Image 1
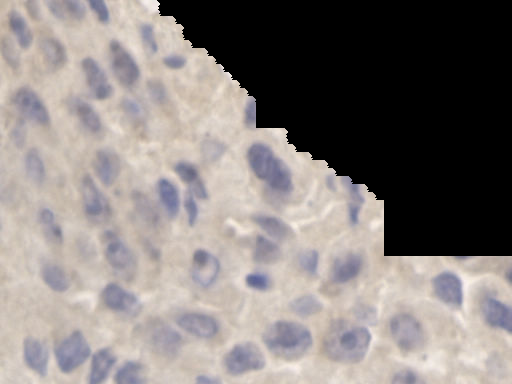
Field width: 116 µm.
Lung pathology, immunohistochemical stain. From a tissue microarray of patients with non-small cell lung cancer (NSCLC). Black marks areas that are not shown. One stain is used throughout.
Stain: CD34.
{"tissue": "tumor"}
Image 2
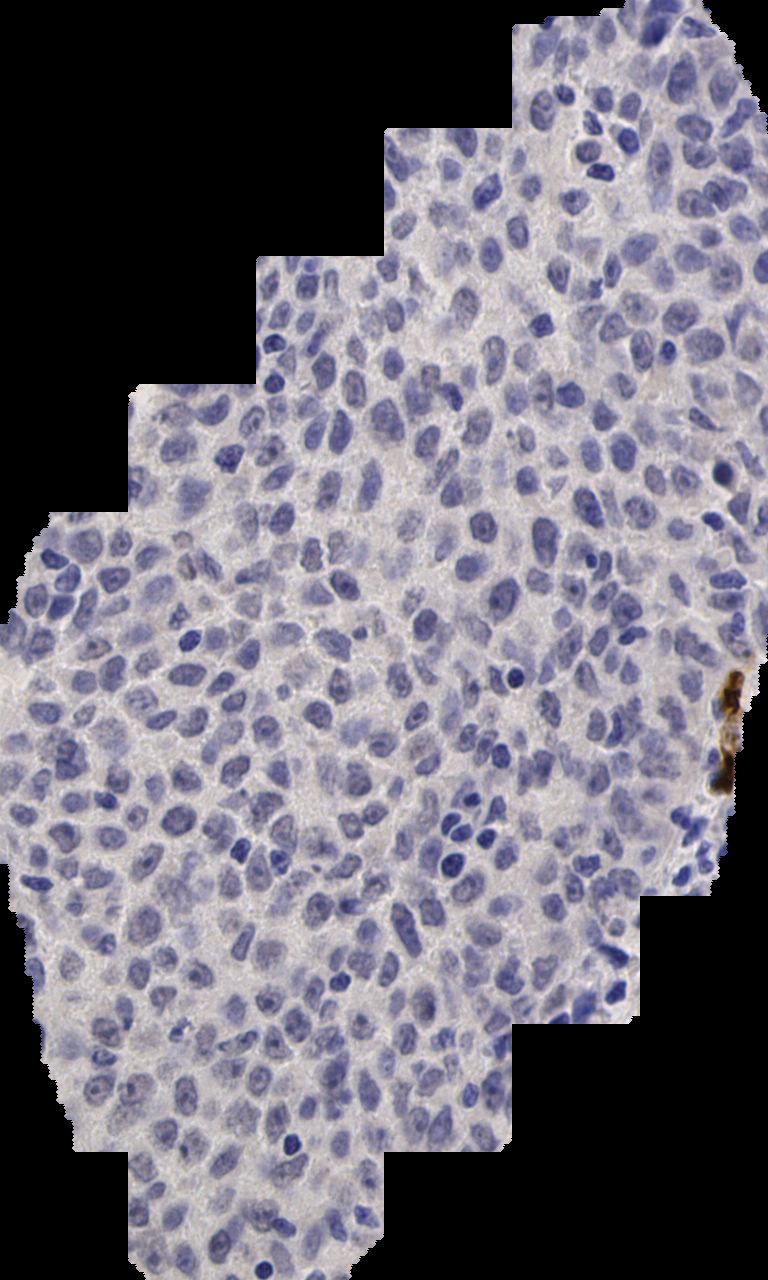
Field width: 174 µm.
{"tissue": "tumor"}